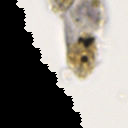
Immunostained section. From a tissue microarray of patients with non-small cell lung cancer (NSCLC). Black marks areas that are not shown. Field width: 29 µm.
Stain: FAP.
Alveolar tissue.